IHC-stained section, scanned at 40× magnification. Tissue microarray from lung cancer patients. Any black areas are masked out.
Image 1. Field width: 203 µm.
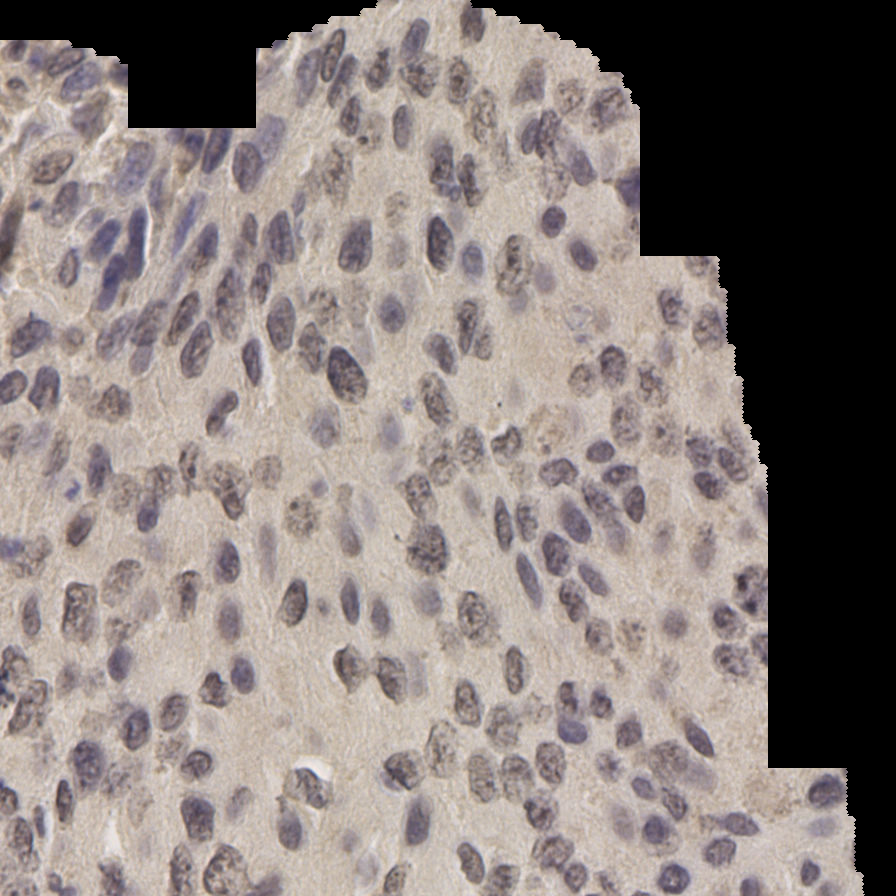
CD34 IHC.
The field consists mainly of tumor.
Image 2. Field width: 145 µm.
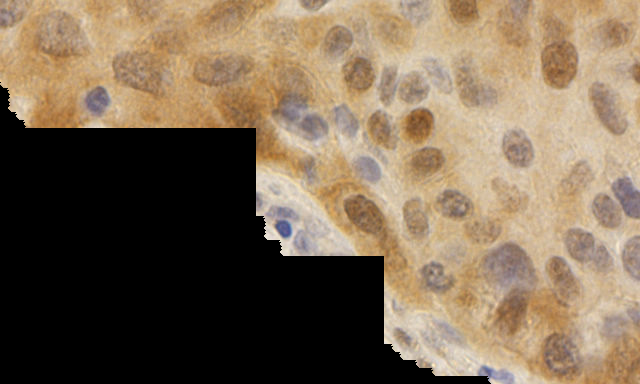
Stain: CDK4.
The field consists mainly of tumor.
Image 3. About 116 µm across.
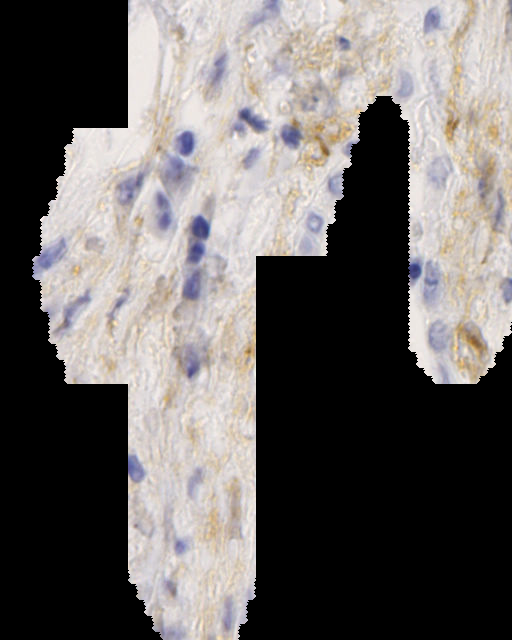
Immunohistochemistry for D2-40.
This field shows stroma.
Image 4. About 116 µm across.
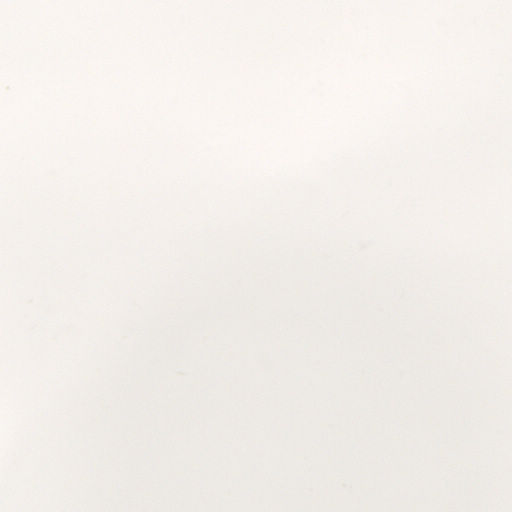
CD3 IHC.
Background.